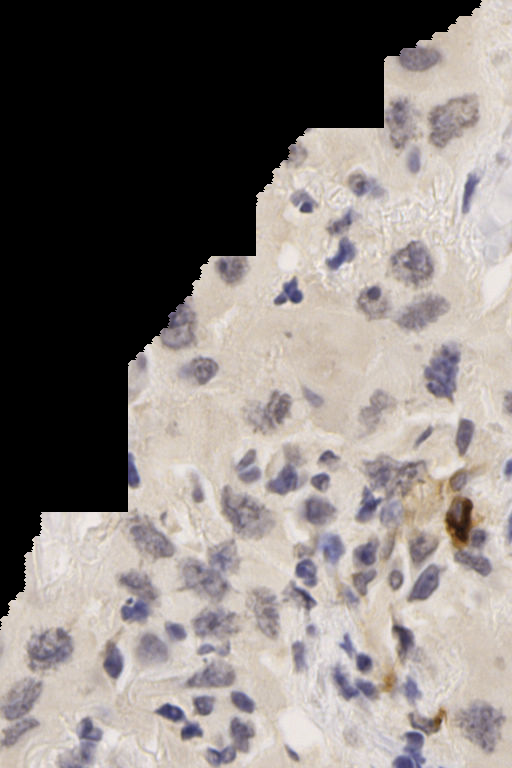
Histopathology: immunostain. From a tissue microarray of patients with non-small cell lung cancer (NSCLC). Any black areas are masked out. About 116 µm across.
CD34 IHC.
Predominantly tumor tissue.